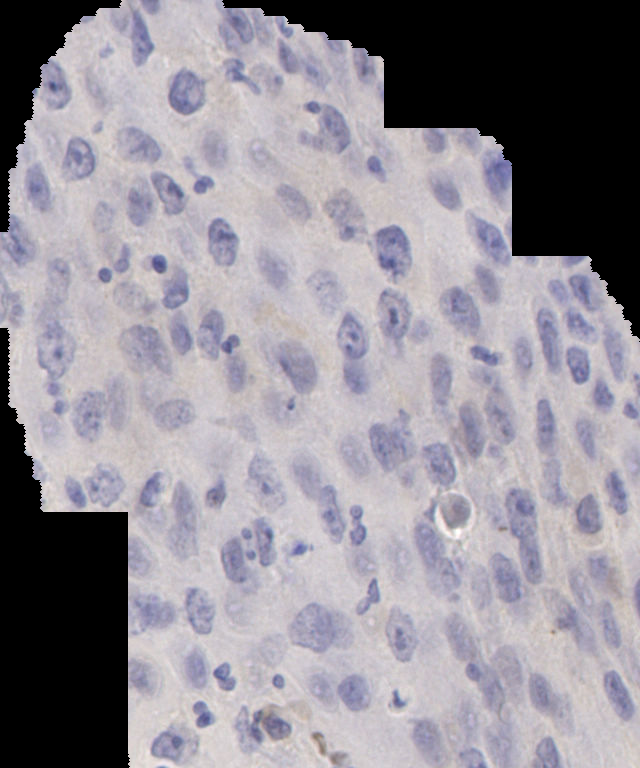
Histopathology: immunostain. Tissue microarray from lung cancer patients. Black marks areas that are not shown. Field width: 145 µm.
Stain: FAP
Tissue: tumor